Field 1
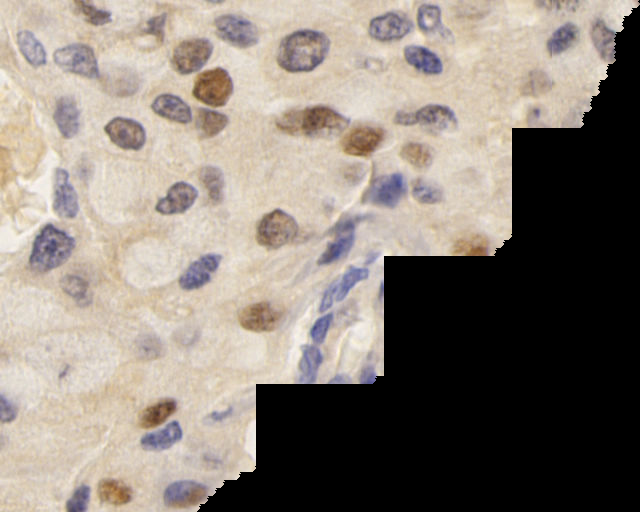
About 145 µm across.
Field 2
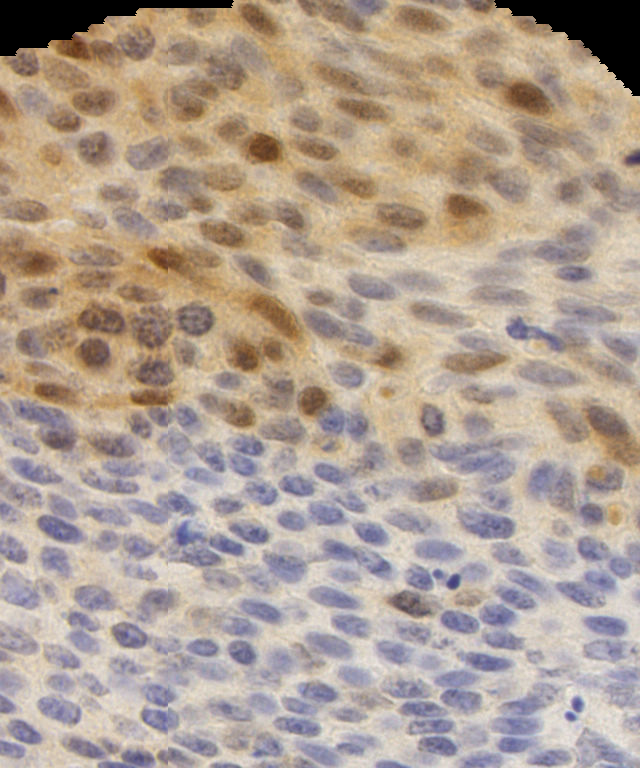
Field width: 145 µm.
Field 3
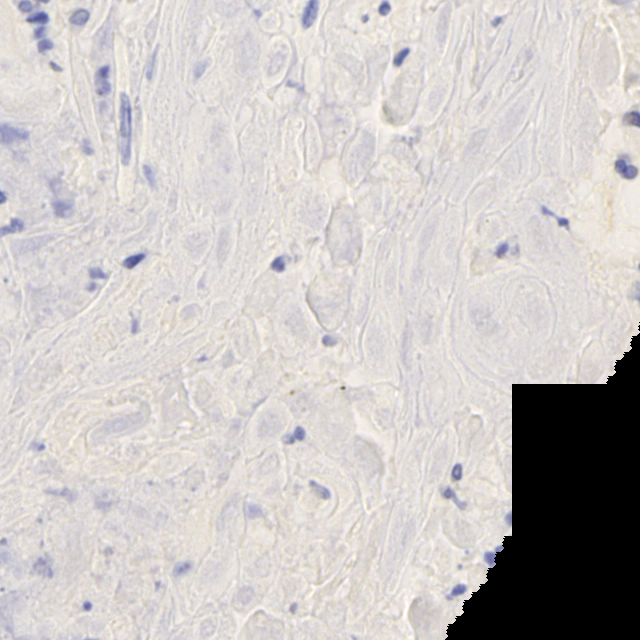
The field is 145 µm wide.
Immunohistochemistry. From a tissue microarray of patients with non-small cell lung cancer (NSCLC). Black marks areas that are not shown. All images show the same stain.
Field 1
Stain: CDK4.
Tumor tissue.
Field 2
Tissue type: tumor tissue.
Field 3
The field consists mainly of necrotic tissue.